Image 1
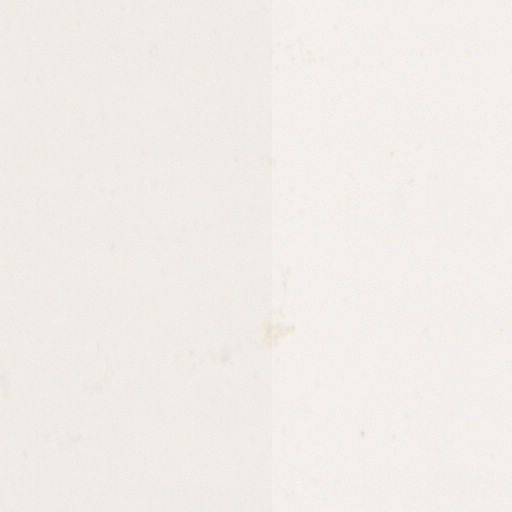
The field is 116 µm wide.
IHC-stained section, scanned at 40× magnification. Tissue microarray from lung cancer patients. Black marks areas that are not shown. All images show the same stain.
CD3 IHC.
{"tissue": "background"}
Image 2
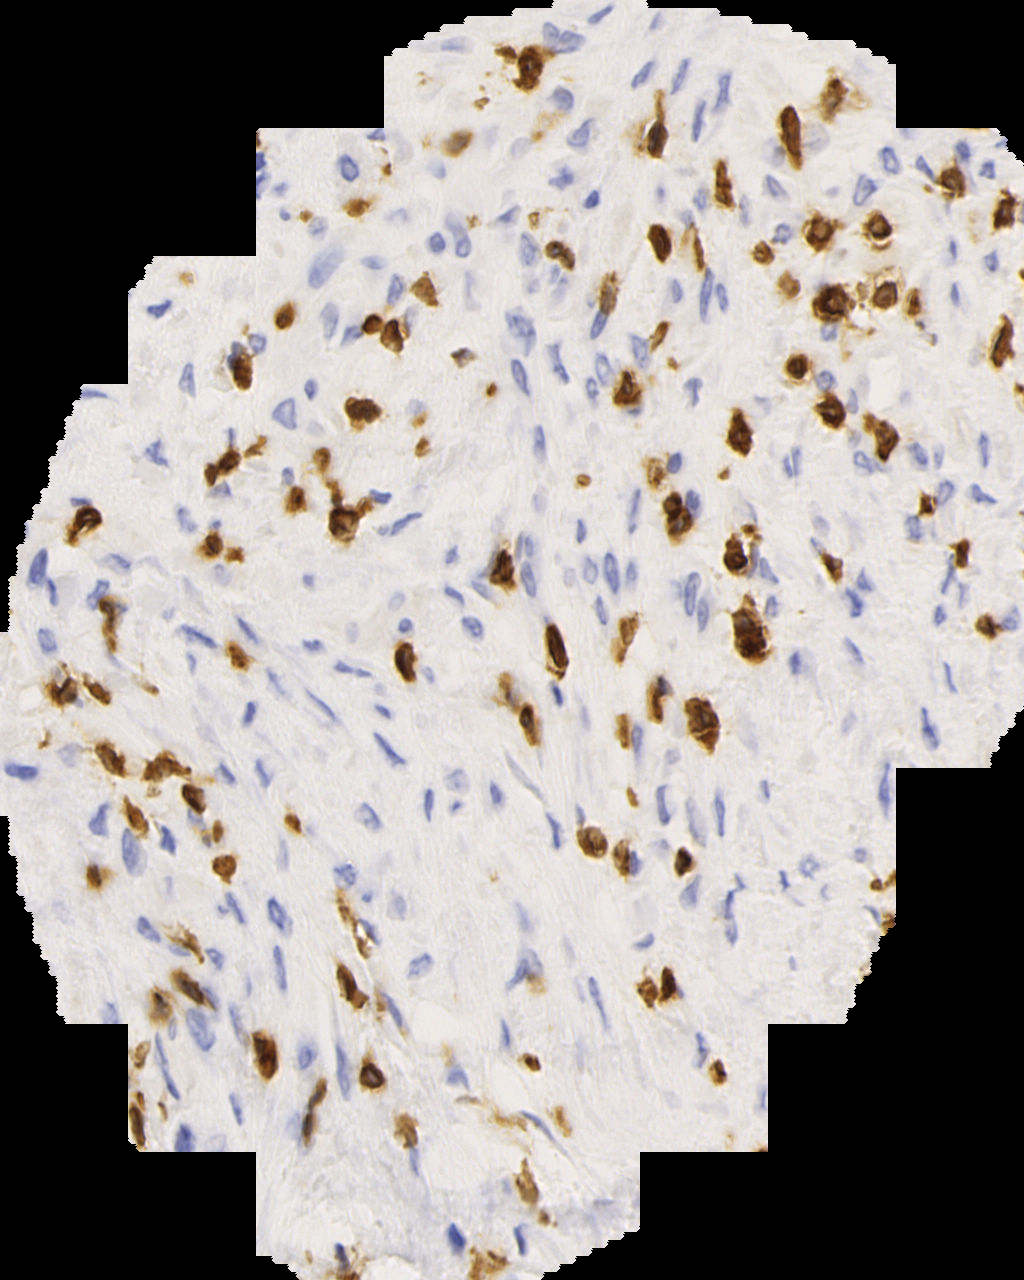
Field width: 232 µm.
{"tissue": "stroma"}